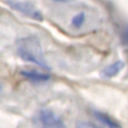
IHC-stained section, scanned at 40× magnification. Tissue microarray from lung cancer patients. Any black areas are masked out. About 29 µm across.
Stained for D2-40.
The region was marked as alveoli.